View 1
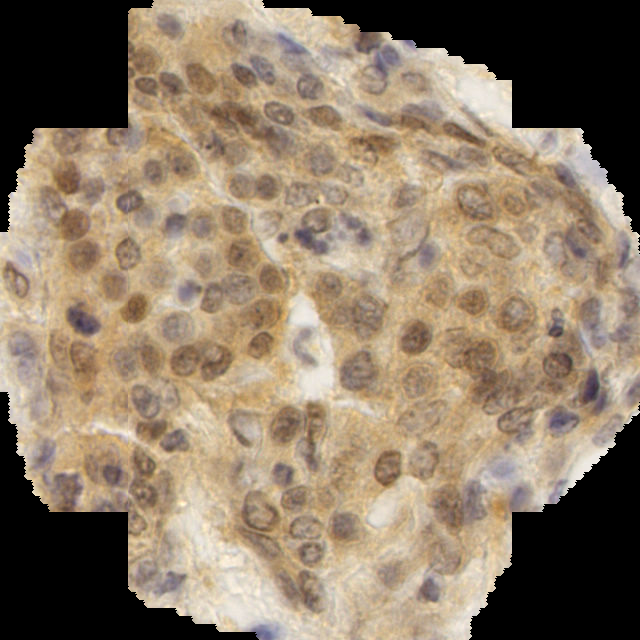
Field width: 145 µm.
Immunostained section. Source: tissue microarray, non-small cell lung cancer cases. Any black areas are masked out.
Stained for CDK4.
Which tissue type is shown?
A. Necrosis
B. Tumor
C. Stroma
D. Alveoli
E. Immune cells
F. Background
B. Tumor
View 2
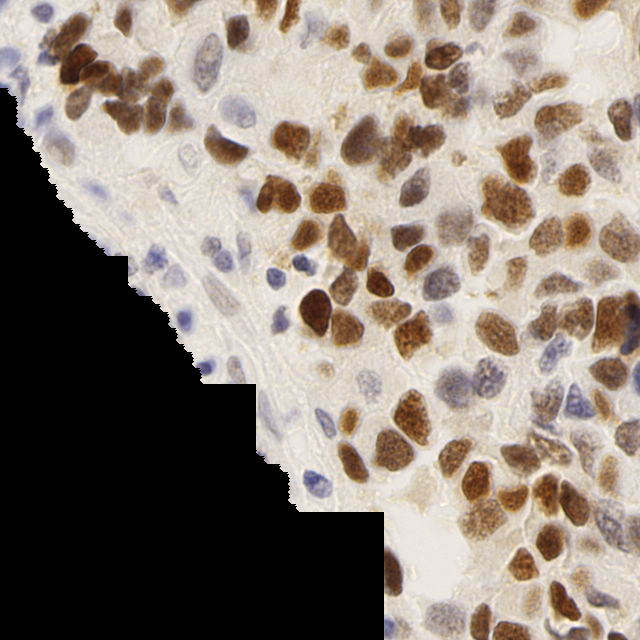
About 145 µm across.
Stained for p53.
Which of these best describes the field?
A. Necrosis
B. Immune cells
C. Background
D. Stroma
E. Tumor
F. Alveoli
E. Tumor